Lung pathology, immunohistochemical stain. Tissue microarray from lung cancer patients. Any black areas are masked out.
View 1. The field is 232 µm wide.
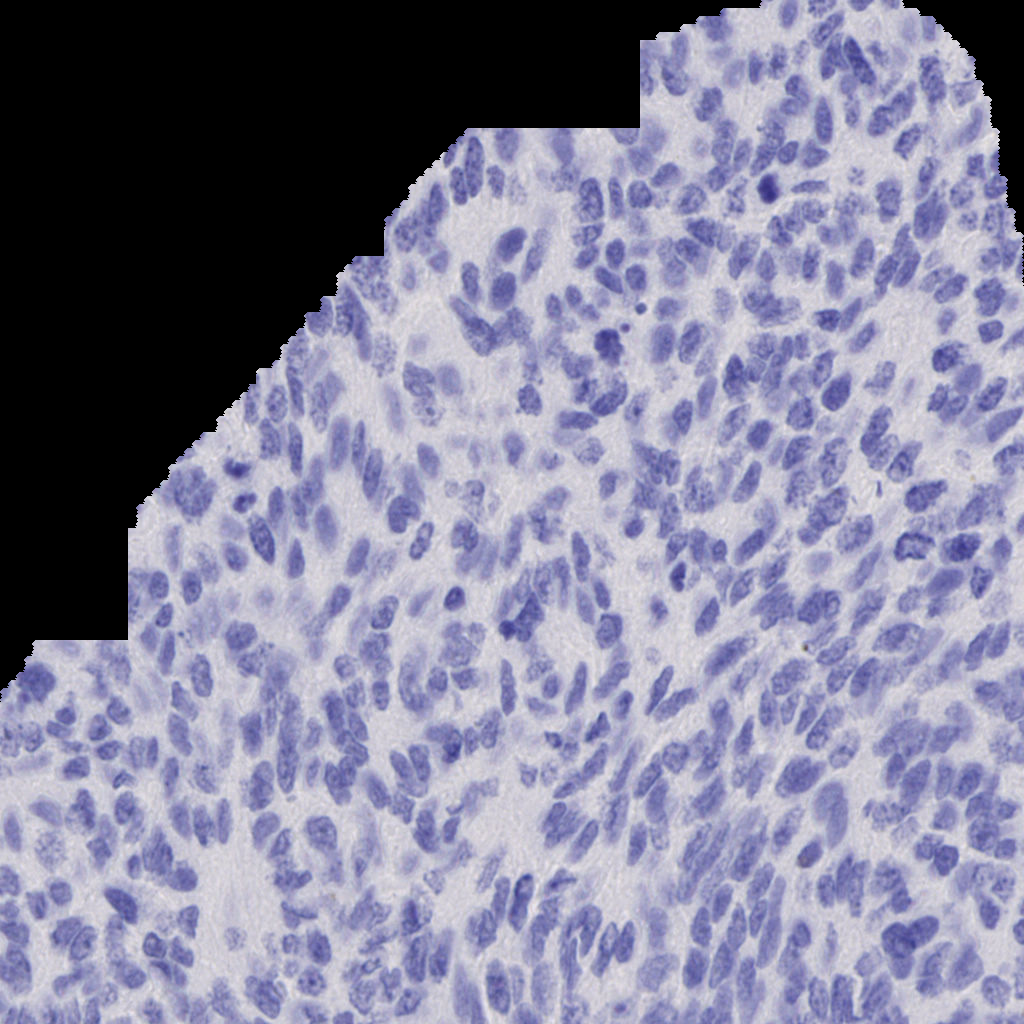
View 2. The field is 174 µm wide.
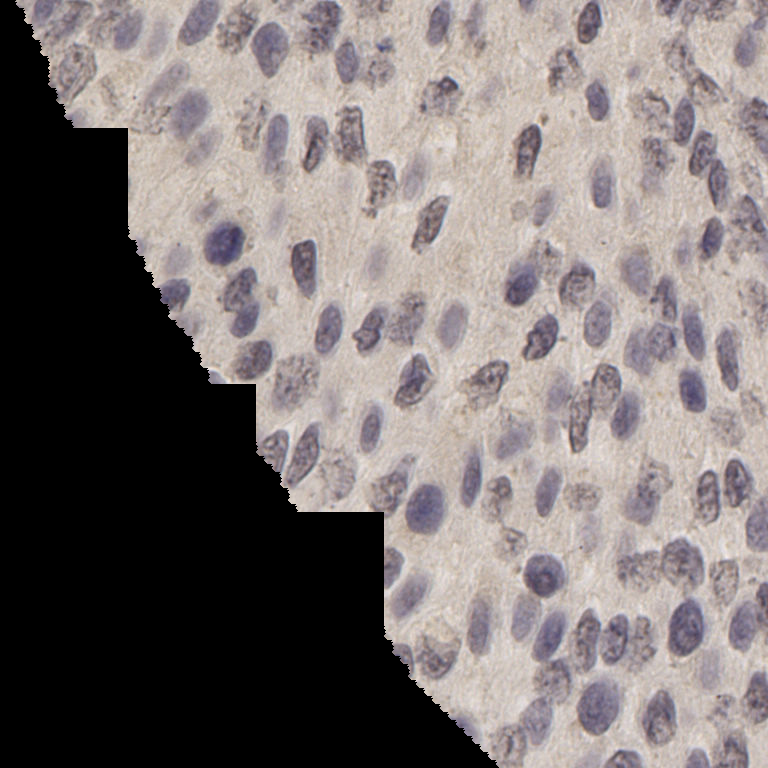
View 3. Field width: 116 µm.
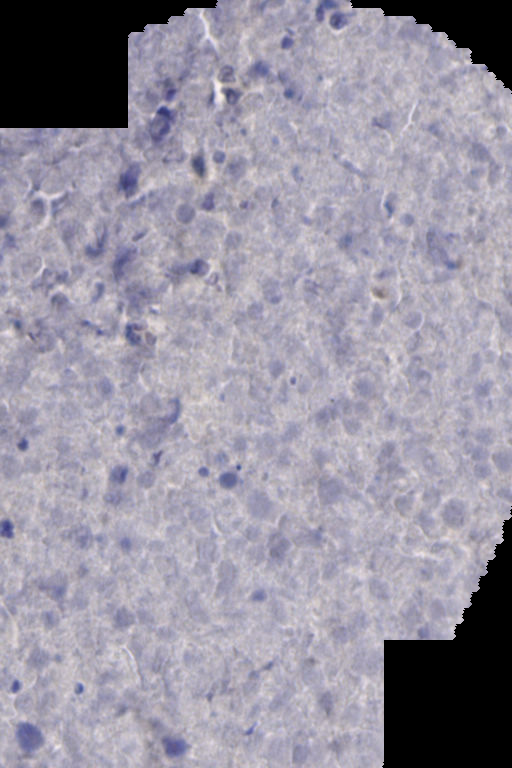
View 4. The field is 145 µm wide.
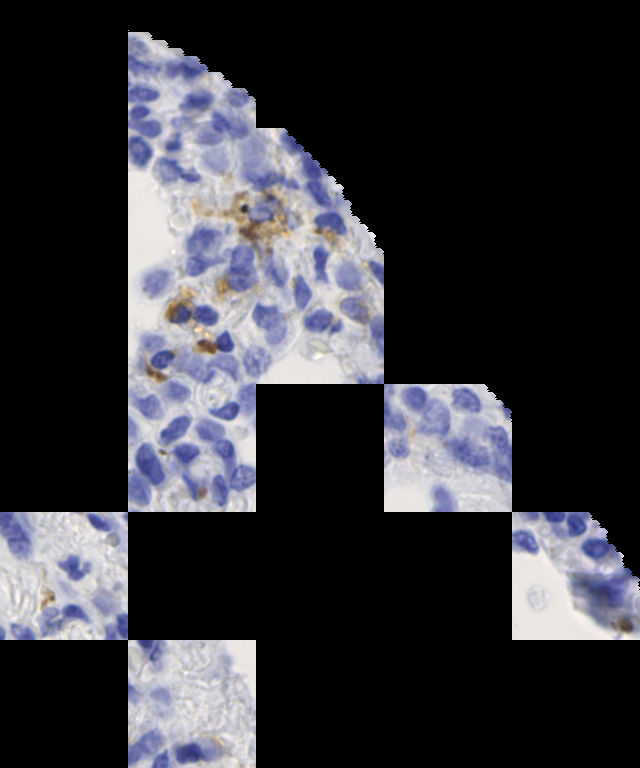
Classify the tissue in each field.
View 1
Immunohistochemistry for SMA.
Tumor cells.
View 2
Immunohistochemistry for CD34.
Tumor cells.
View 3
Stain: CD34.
Necrosis.
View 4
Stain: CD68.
Alveolar tissue.